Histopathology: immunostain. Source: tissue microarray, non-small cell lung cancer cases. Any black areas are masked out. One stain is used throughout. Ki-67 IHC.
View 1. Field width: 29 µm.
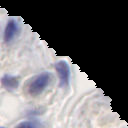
Alveolar tissue.
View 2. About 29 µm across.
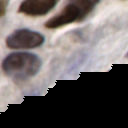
Tissue type: tumor.
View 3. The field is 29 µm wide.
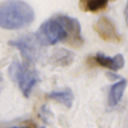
The field consists mainly of alveolar tissue.
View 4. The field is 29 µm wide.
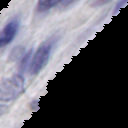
The field consists mainly of stromal tissue.